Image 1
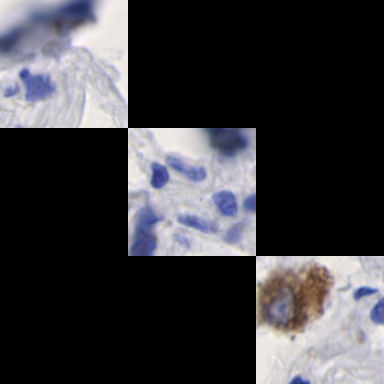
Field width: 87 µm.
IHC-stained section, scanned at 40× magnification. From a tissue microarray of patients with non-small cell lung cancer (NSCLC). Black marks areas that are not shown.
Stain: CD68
Tissue: alveoli
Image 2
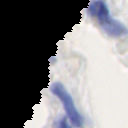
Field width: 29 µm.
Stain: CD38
Tissue: alveoli
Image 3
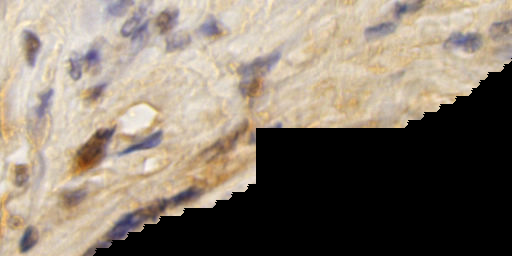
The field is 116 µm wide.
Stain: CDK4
Tissue: stroma